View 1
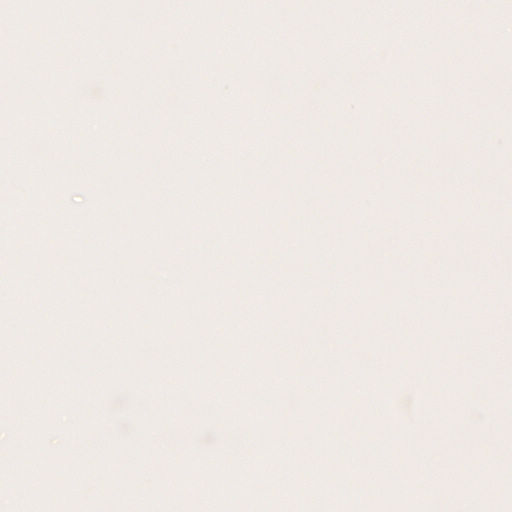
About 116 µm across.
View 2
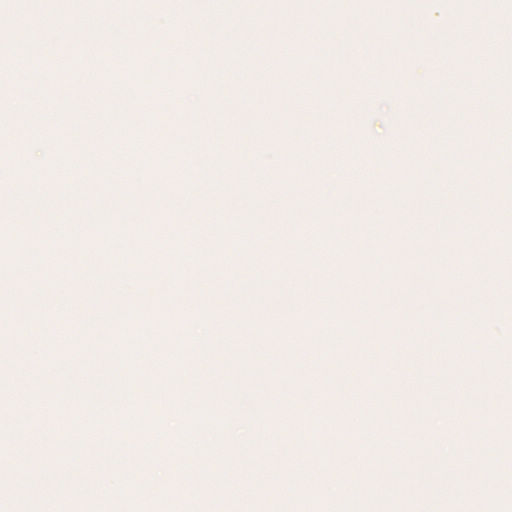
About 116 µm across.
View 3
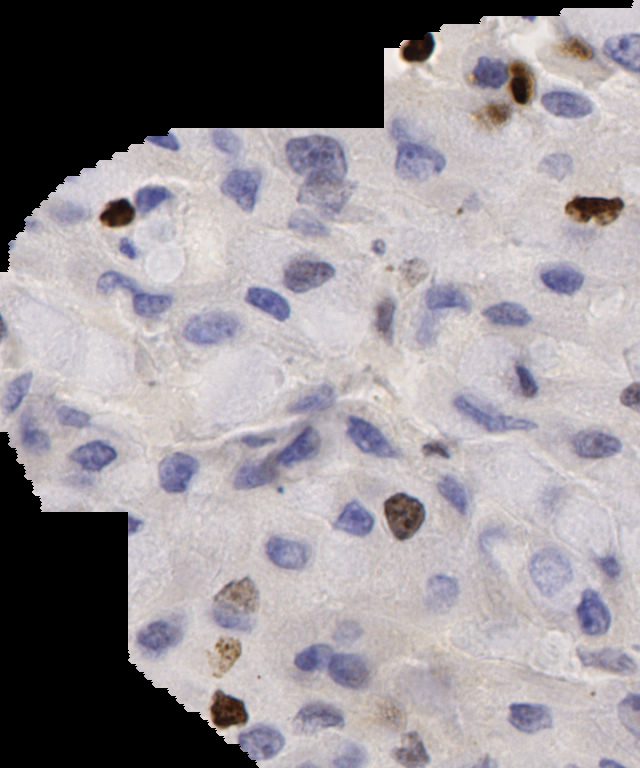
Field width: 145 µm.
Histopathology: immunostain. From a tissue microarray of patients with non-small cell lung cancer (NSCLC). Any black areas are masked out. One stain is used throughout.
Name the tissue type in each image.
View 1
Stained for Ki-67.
Background.
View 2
Background.
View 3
Tumor.